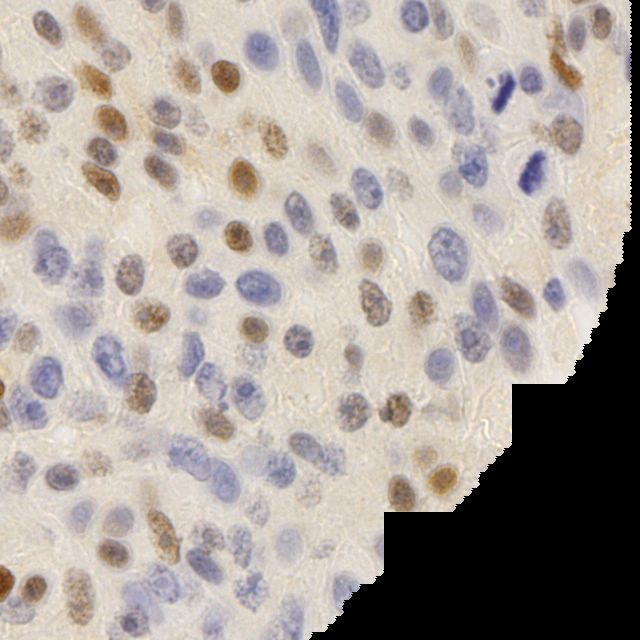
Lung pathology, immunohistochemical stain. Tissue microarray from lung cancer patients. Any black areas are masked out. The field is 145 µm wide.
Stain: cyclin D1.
{"tissue": "tumor"}